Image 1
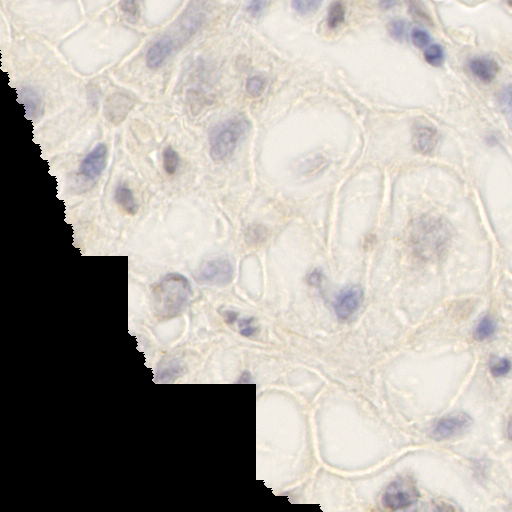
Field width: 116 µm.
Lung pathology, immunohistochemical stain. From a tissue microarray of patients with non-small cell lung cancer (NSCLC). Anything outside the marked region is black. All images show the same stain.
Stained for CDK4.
The region was marked as tumor.
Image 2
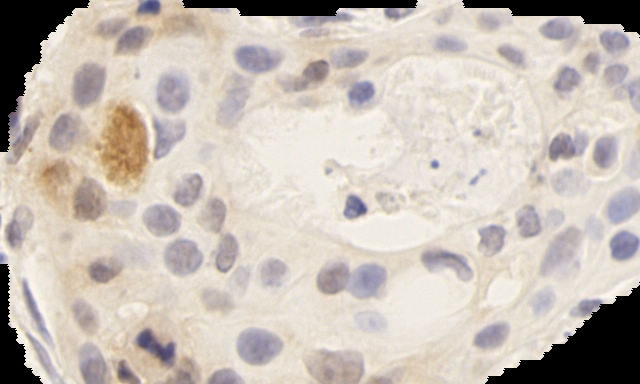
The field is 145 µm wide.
Tissue type: tumor.